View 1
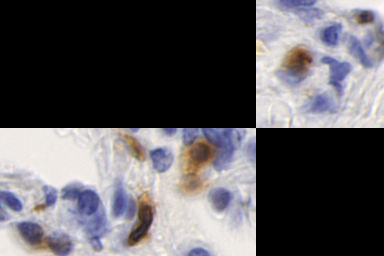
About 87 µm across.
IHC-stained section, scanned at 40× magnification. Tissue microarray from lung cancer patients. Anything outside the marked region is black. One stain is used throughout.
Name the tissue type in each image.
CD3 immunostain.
Alveoli.
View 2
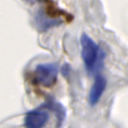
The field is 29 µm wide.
Alveoli.